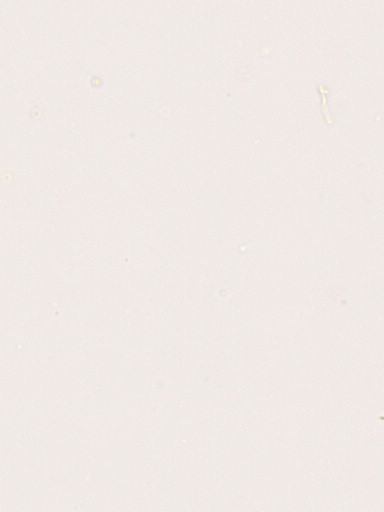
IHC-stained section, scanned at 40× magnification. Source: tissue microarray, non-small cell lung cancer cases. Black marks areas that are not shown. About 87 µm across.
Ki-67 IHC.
Tissue type: background.